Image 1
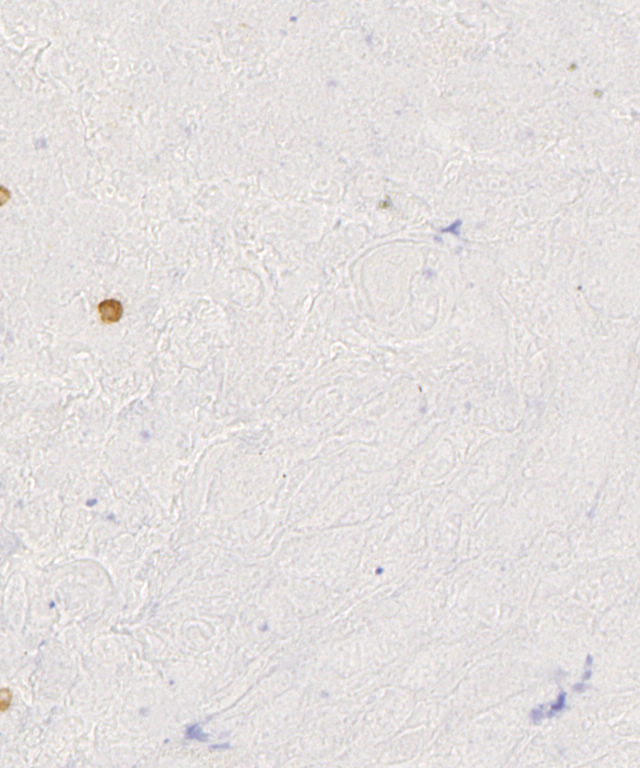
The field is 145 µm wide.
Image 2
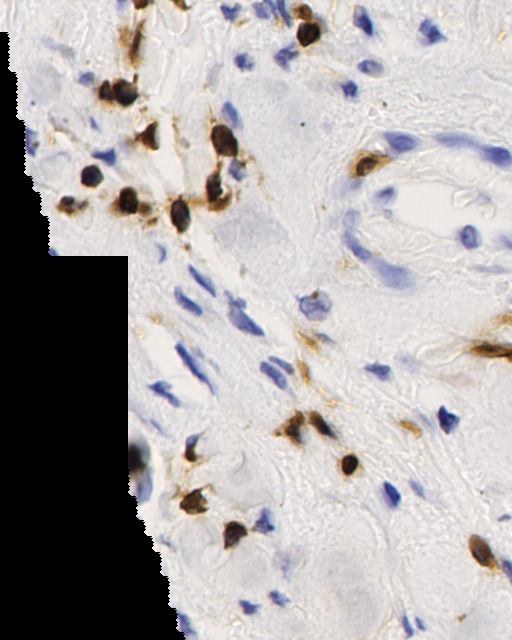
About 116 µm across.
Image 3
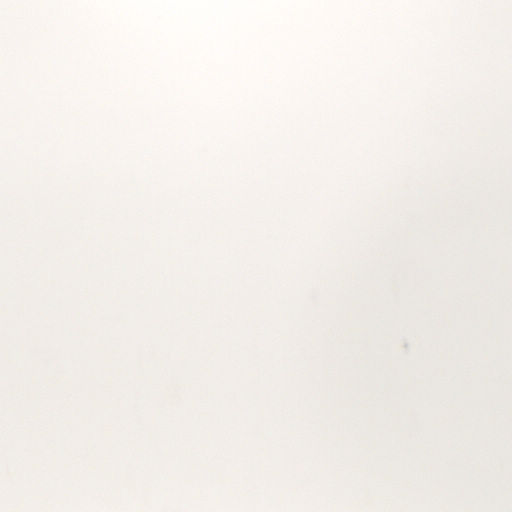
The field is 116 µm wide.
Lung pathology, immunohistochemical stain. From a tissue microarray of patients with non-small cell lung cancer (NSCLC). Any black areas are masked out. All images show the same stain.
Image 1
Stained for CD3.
This field shows necrosis.
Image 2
Predominantly stroma.
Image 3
Background.